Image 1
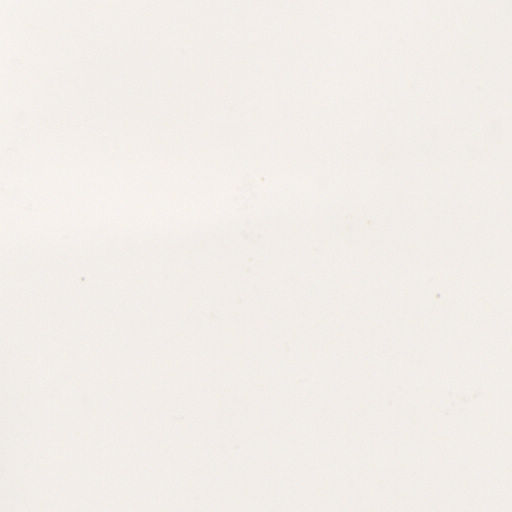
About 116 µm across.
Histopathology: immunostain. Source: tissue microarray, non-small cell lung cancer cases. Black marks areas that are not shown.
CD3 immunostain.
Background.
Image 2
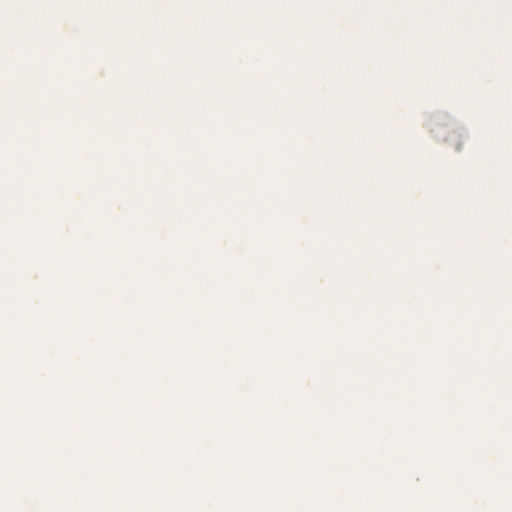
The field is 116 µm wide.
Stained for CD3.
Background.
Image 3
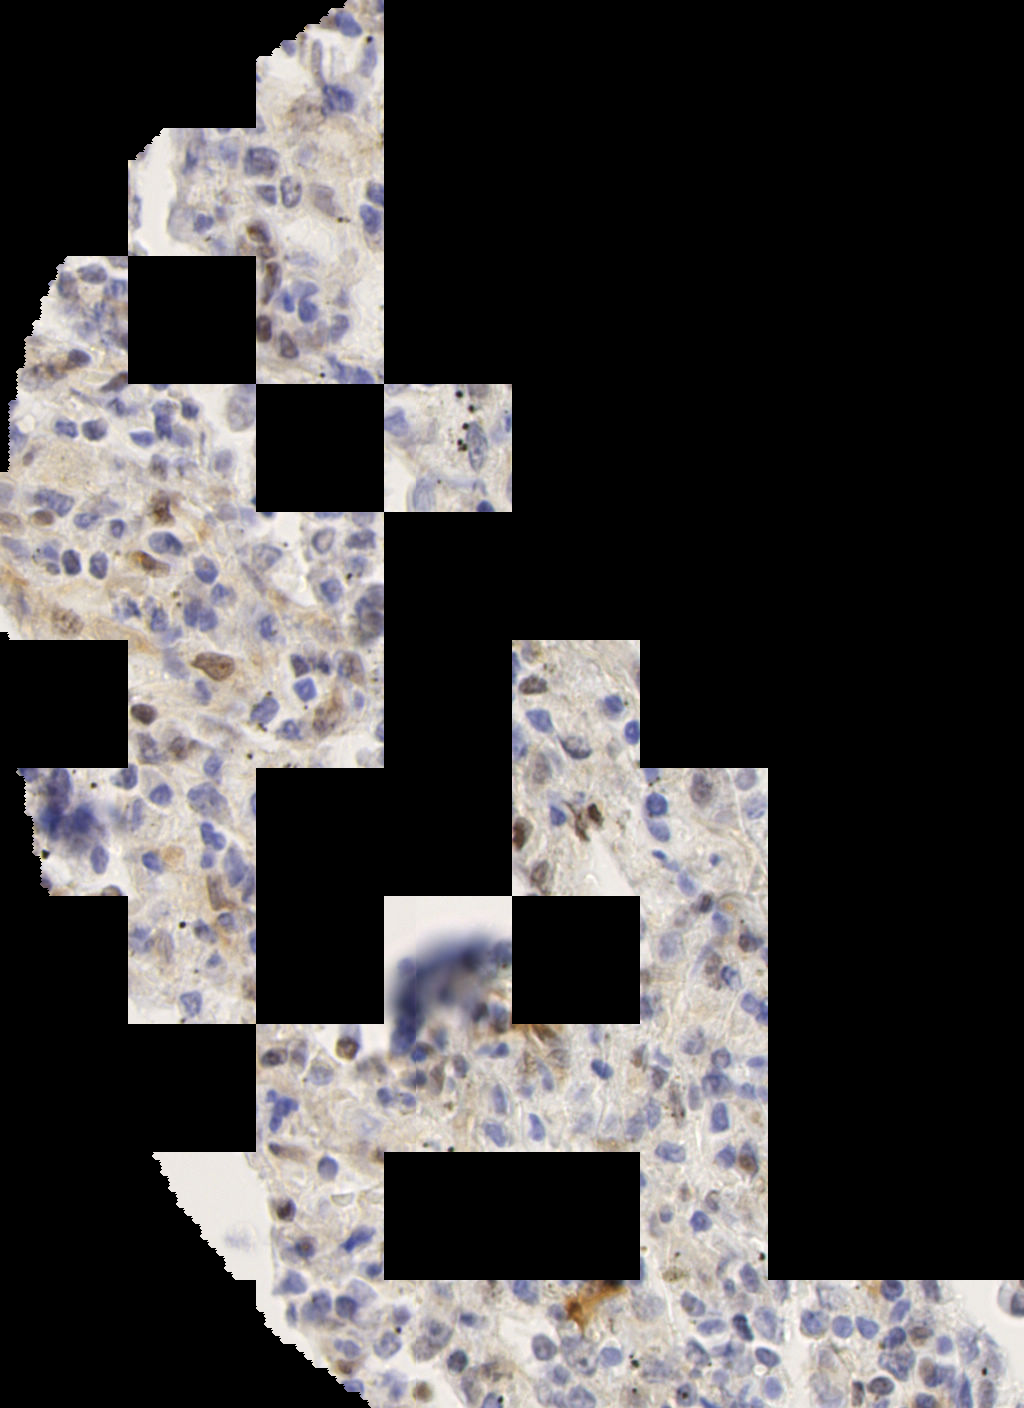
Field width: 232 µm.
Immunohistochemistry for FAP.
Alveoli.